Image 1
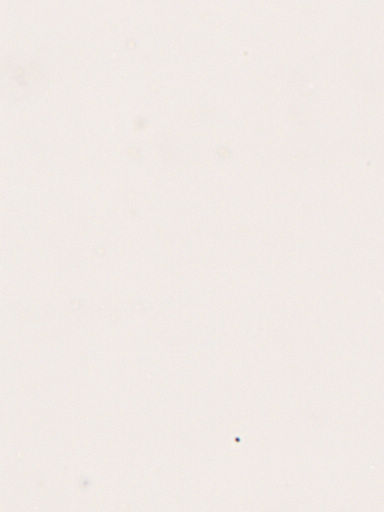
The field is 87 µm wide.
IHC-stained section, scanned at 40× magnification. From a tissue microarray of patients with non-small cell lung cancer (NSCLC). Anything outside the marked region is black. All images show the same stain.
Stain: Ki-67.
Tissue type: background.
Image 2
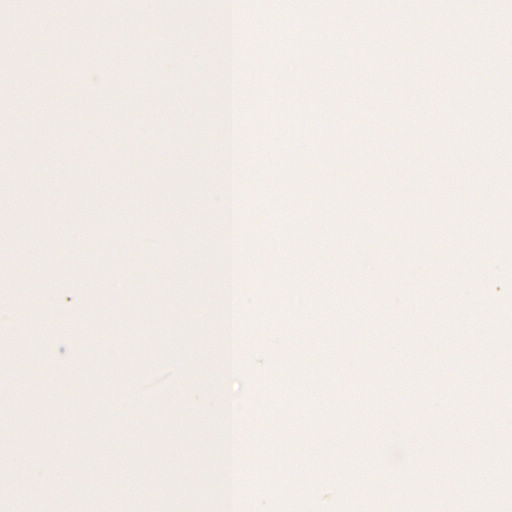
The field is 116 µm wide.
Tissue type: background.
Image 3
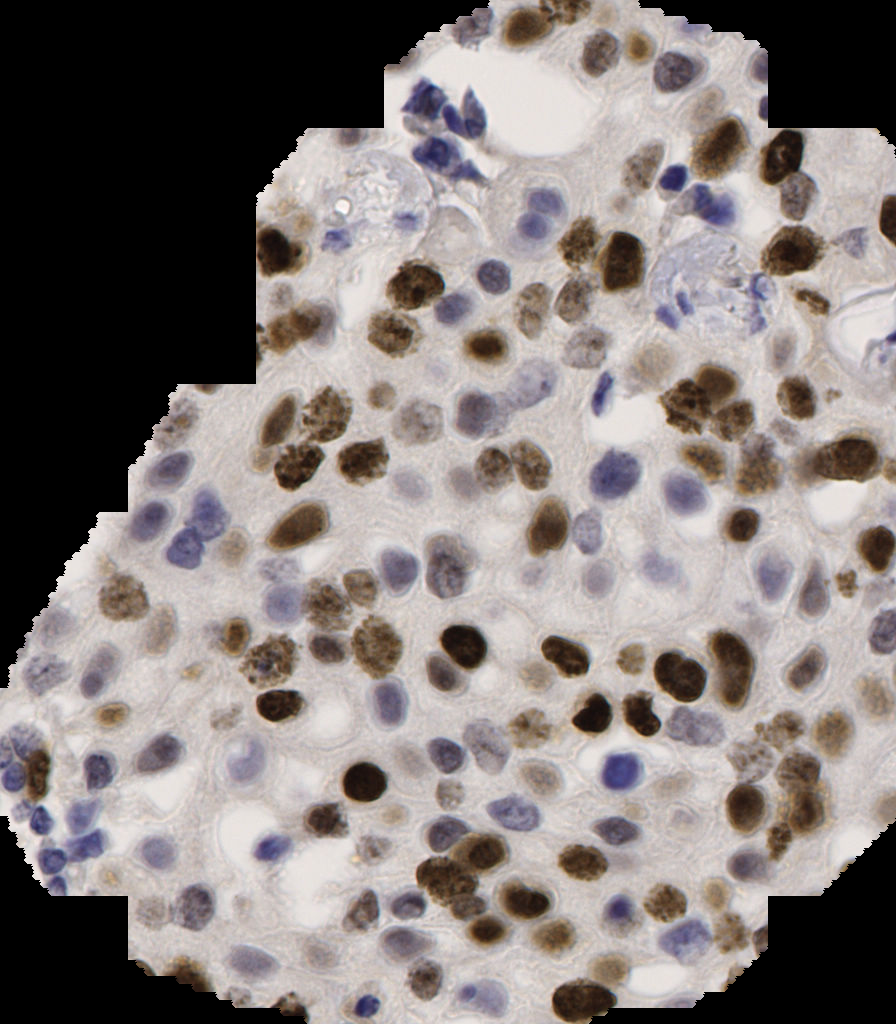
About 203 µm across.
Tumor cells.
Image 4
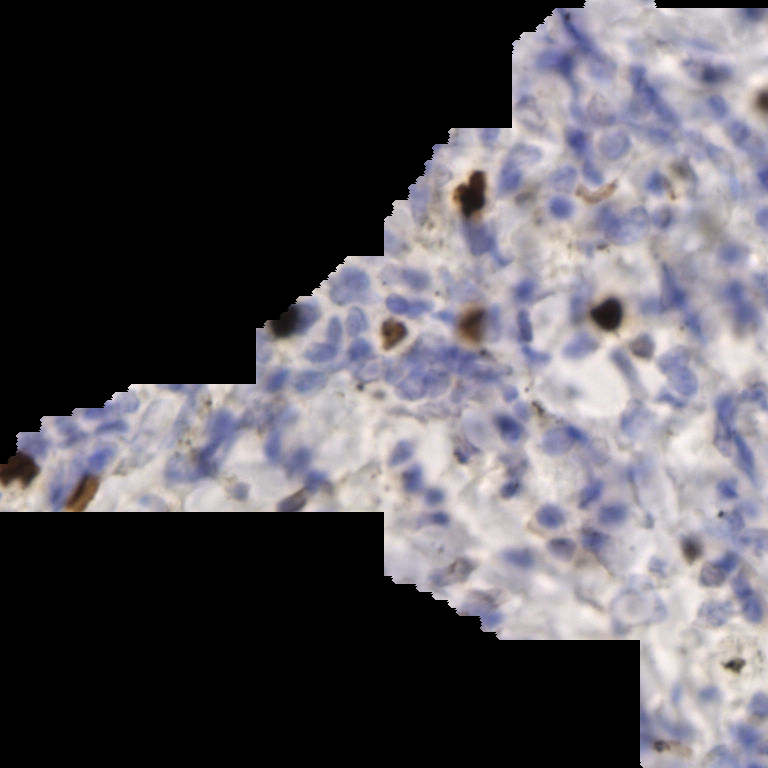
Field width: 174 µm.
The field consists mainly of stroma.